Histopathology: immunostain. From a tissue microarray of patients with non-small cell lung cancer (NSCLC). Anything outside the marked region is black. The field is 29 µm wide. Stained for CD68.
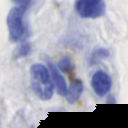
This field shows alveolar tissue.